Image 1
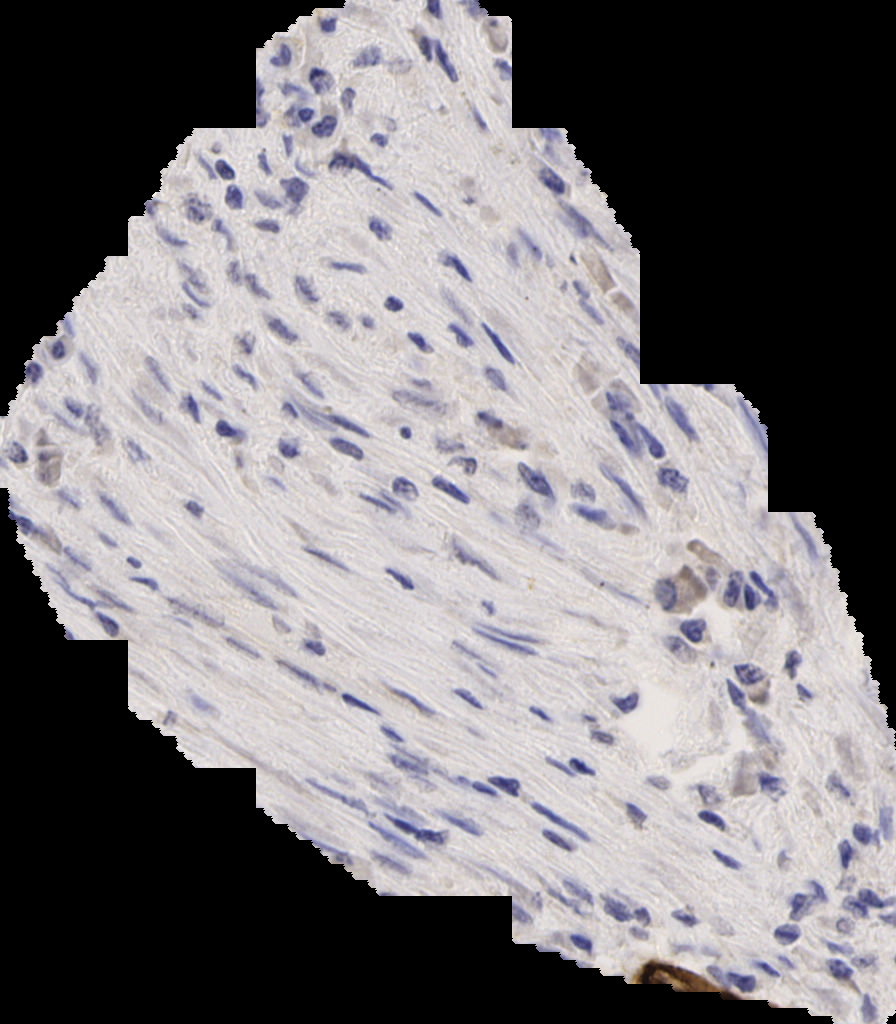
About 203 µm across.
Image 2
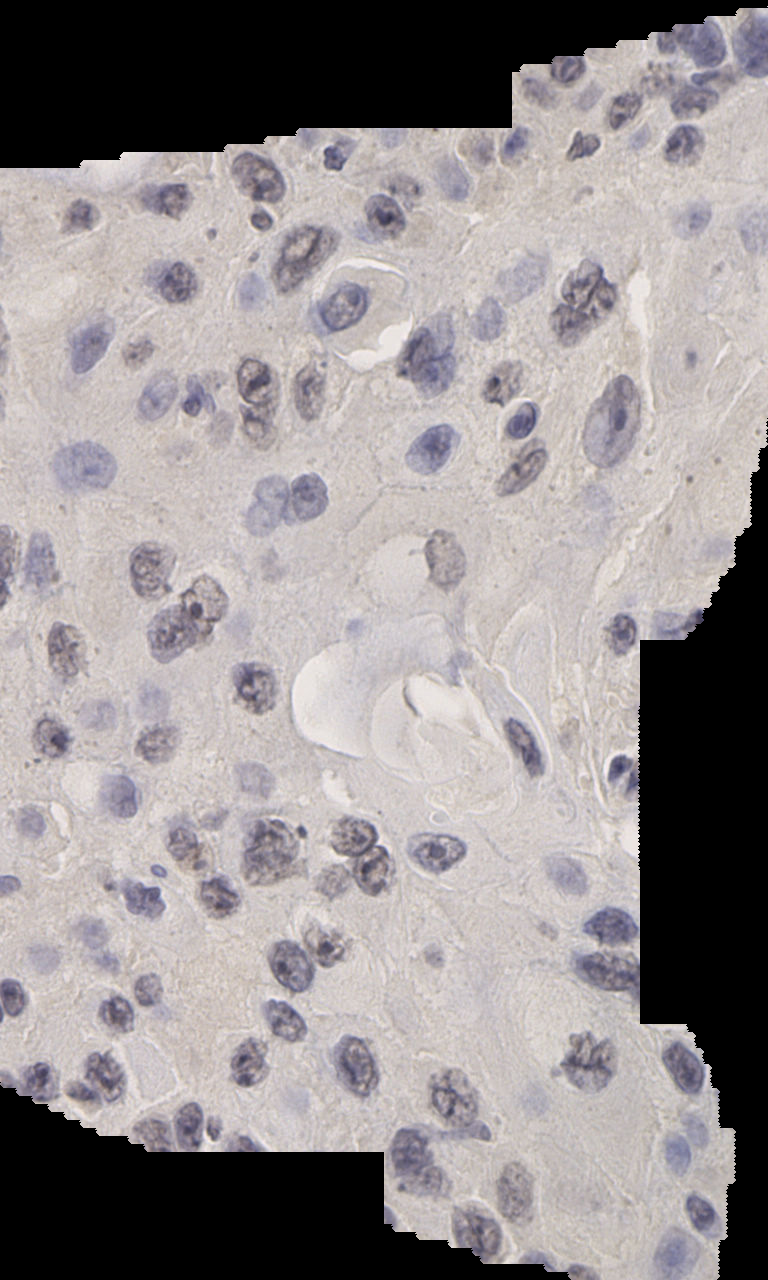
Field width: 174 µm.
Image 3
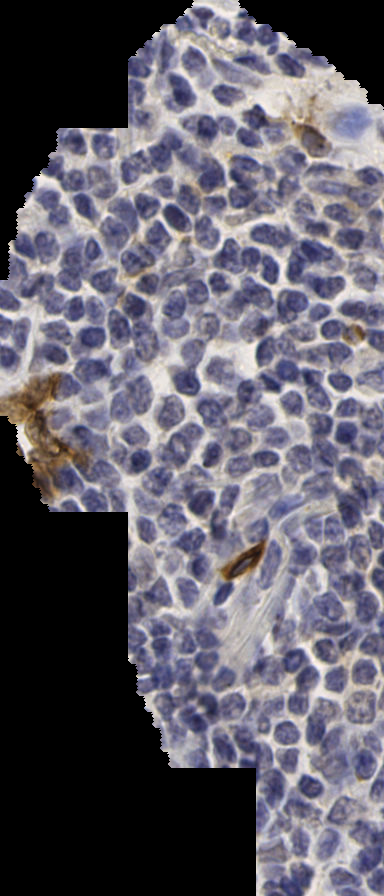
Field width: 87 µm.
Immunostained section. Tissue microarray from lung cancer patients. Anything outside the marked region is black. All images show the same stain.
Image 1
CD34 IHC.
The region was marked as stroma.
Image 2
Tissue type: tumor.
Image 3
The region was marked as immune cells.